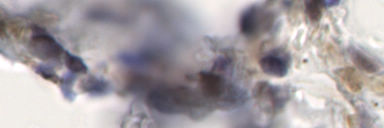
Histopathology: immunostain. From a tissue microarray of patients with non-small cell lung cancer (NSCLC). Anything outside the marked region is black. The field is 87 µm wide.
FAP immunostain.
The region was marked as alveoli.